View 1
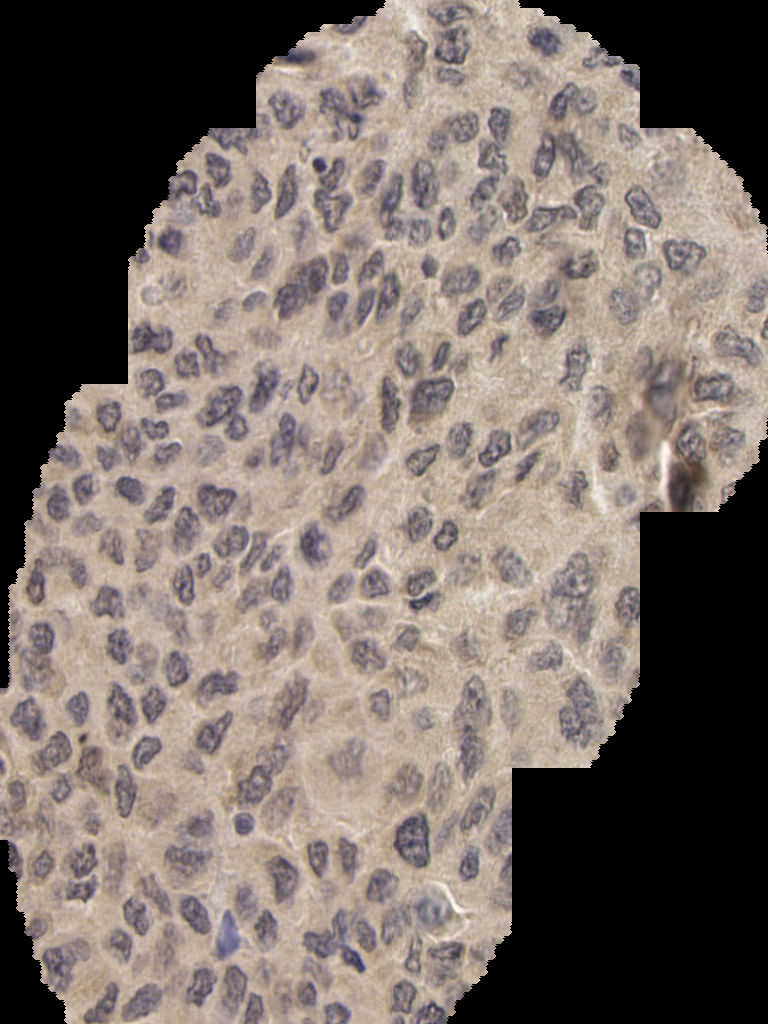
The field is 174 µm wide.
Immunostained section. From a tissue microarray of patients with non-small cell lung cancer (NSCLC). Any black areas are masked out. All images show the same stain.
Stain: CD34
Tissue: tumor
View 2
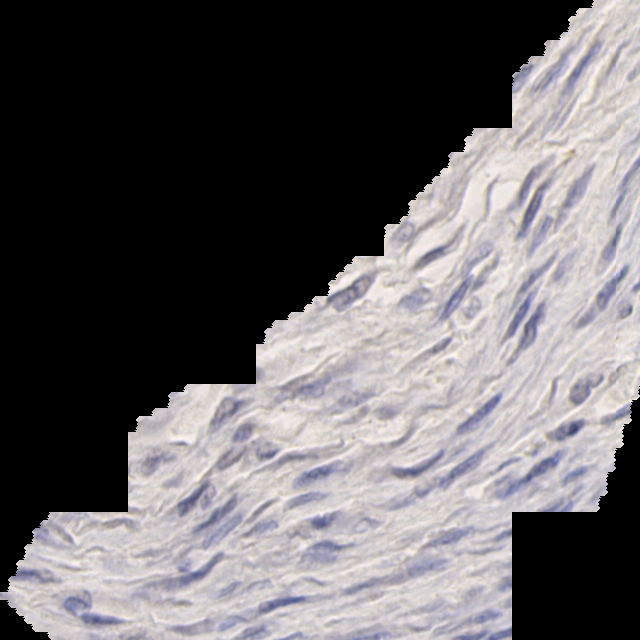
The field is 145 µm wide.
Tissue: stroma
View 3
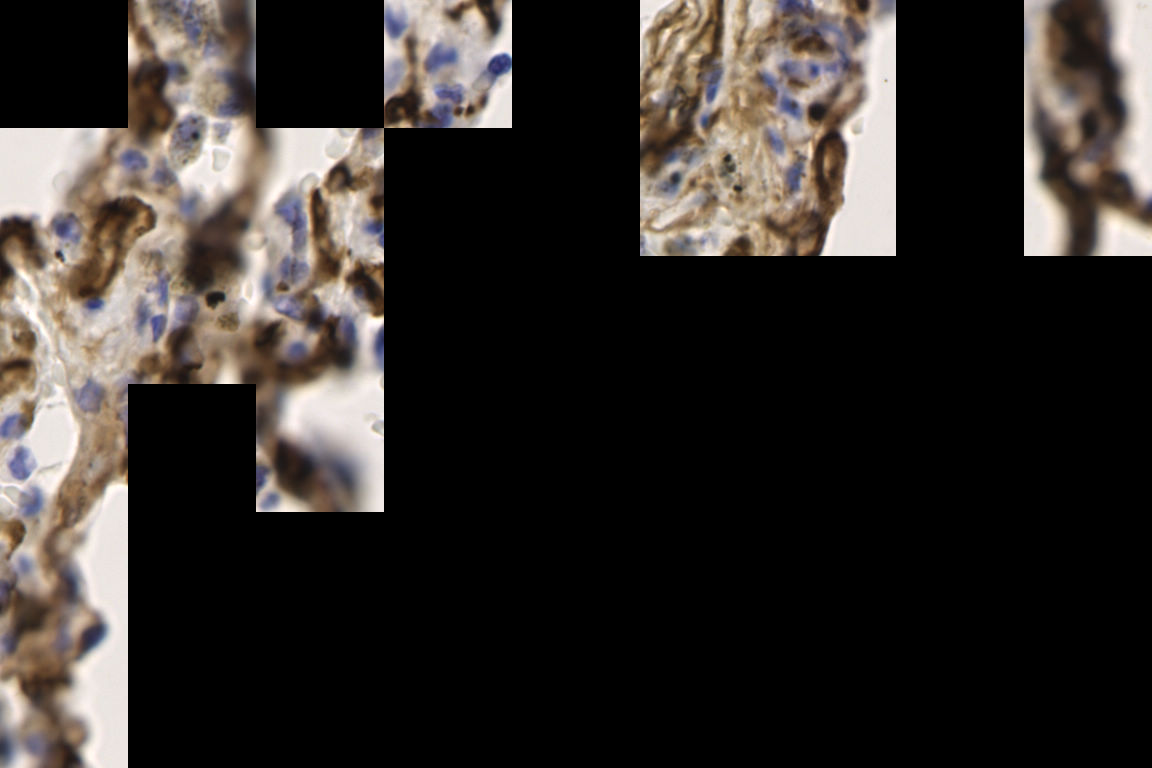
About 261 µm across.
Tissue: alveoli